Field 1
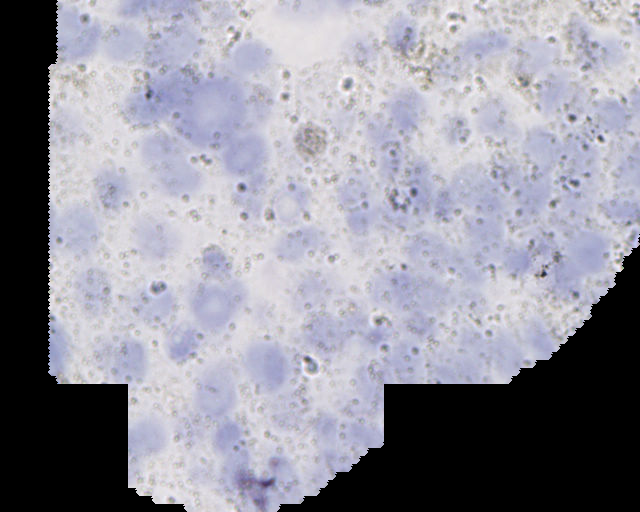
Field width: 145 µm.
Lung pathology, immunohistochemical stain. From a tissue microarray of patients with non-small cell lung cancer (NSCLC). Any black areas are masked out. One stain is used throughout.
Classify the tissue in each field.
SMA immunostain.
Tumor cells.
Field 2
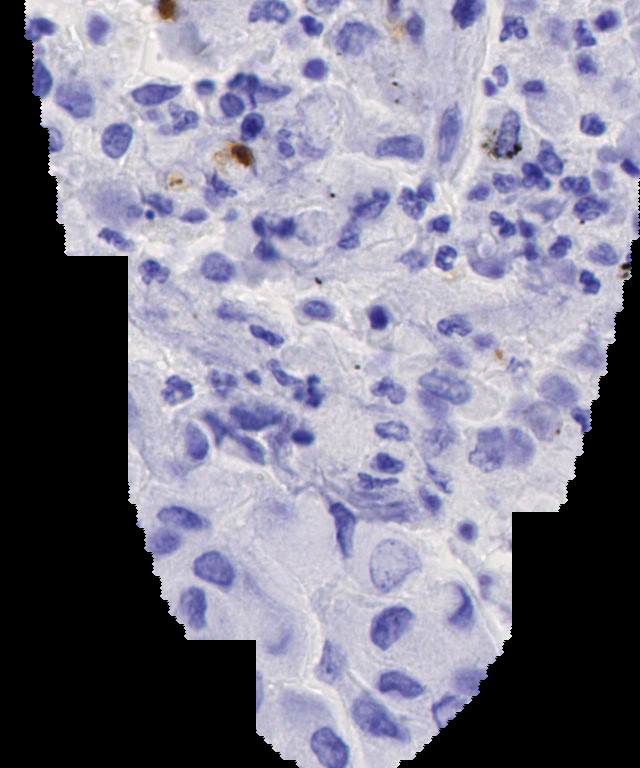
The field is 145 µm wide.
Tumor cells.
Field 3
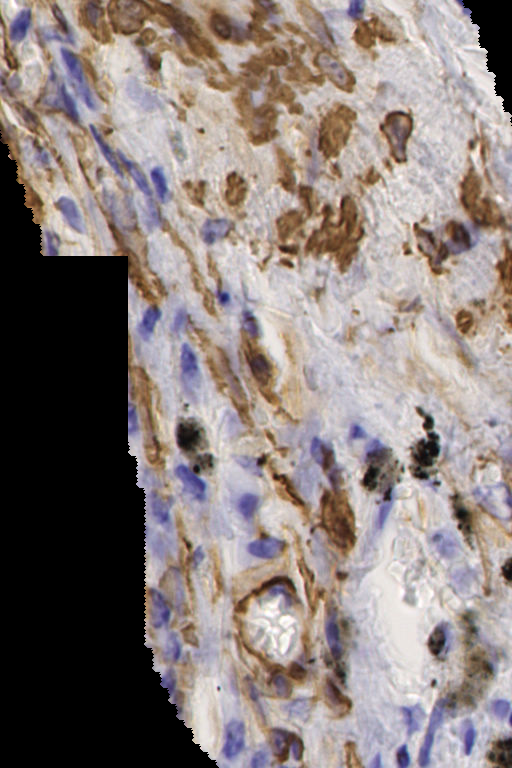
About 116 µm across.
Stromal tissue.
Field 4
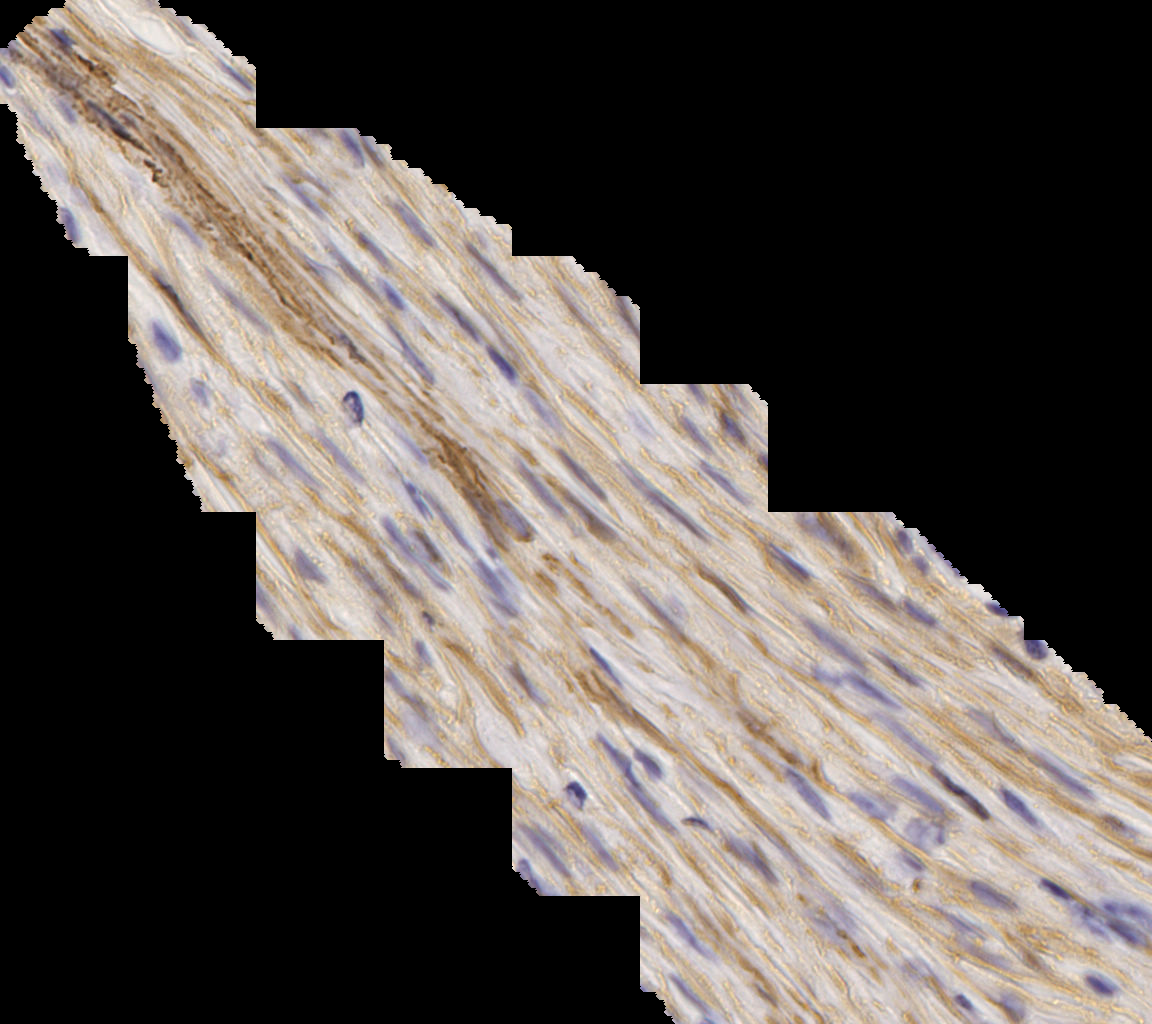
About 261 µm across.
Stromal tissue.